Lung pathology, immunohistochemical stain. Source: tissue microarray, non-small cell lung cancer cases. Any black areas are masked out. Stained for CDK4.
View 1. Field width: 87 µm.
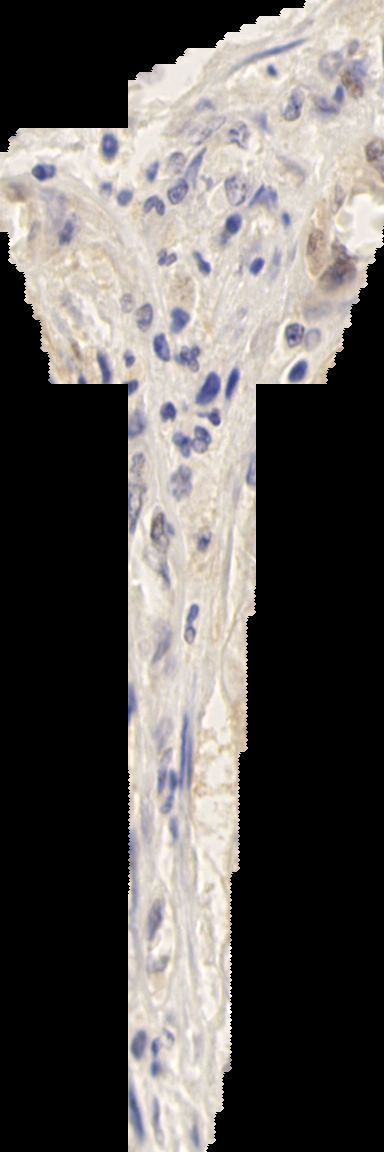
{"tissue": "stroma"}
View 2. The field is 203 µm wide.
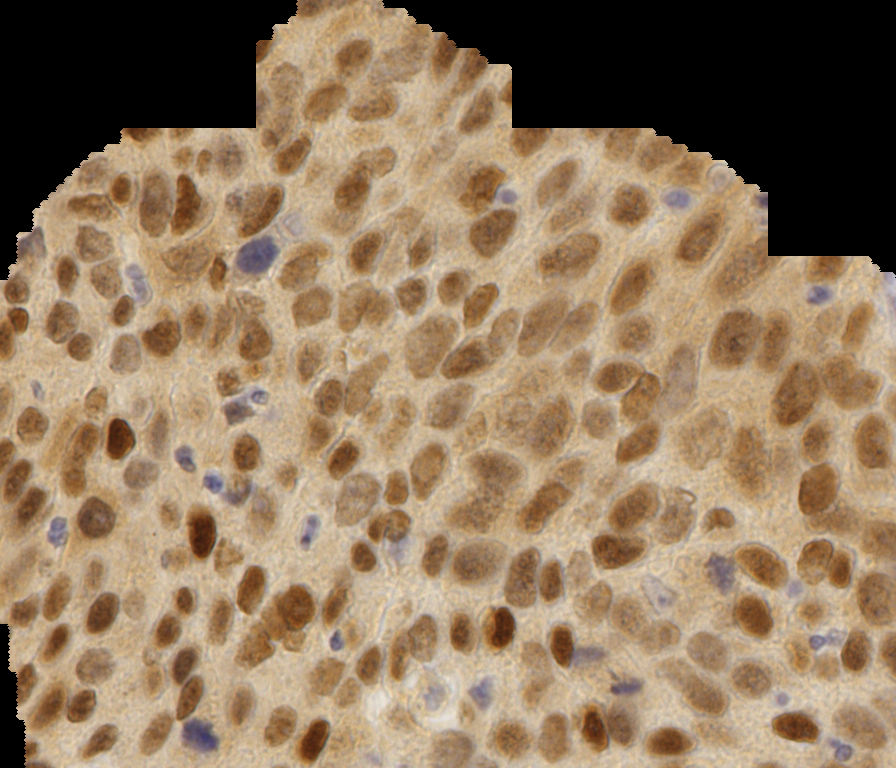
{"tissue": "tumor"}